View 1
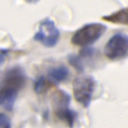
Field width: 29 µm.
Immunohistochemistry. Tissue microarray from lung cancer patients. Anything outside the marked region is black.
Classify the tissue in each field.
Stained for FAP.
Alveoli.
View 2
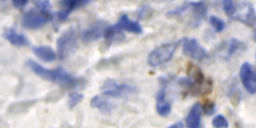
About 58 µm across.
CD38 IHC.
Alveoli.
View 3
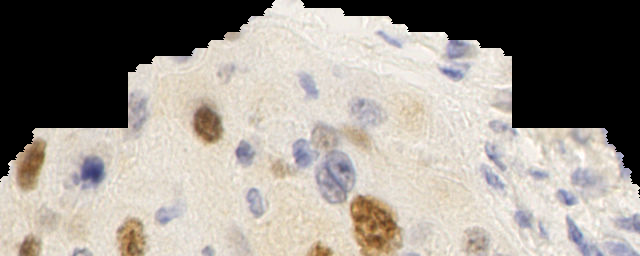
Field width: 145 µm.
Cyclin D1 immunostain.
Tumor.